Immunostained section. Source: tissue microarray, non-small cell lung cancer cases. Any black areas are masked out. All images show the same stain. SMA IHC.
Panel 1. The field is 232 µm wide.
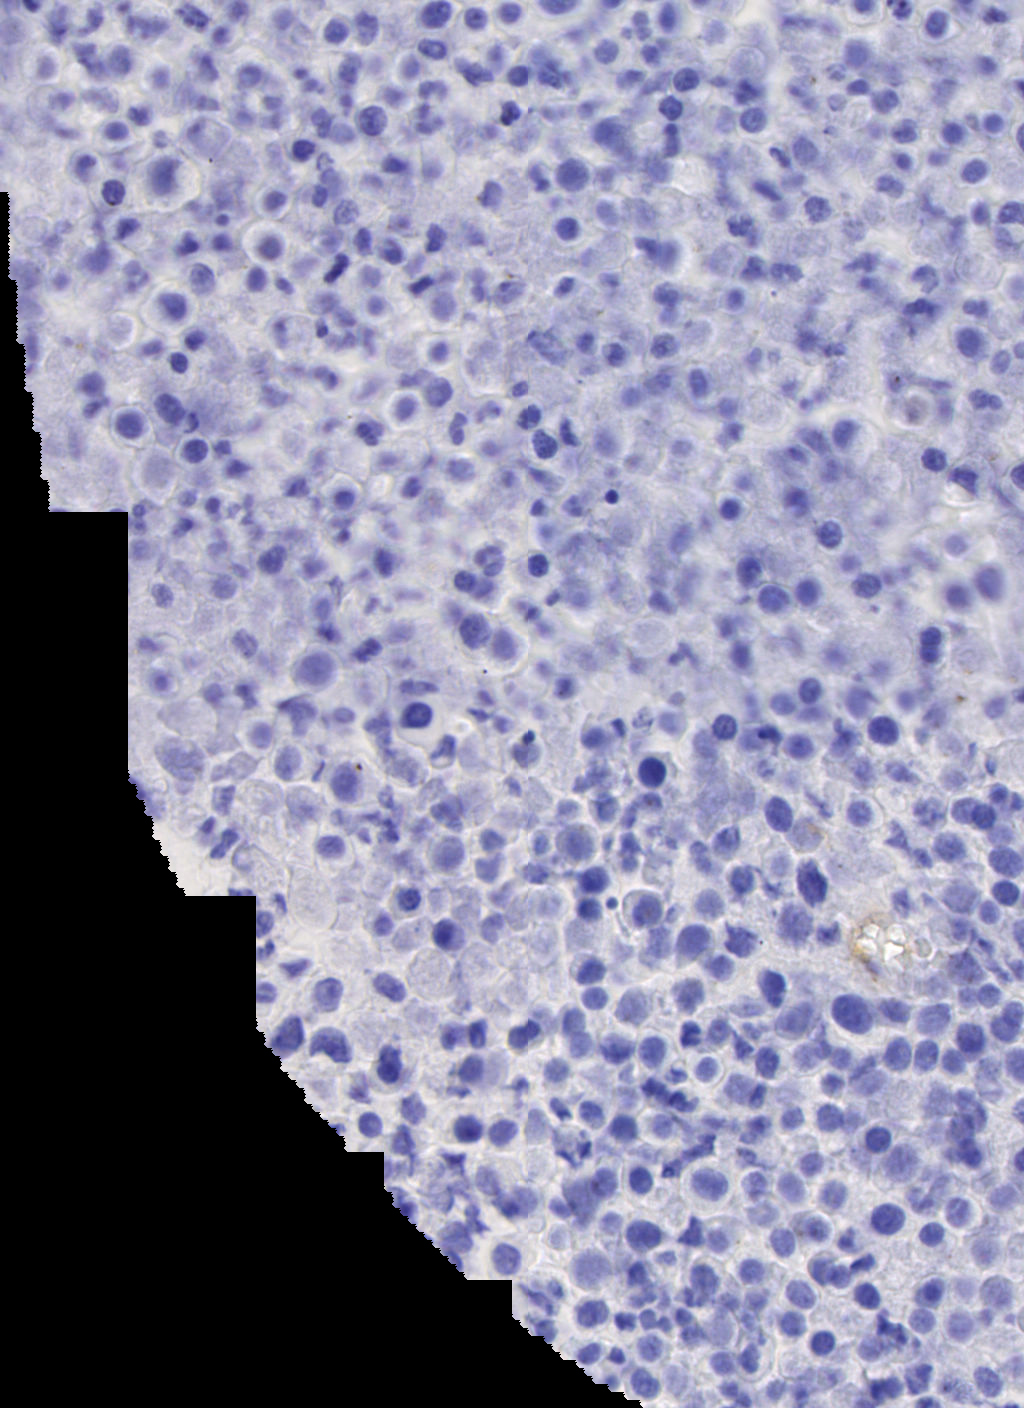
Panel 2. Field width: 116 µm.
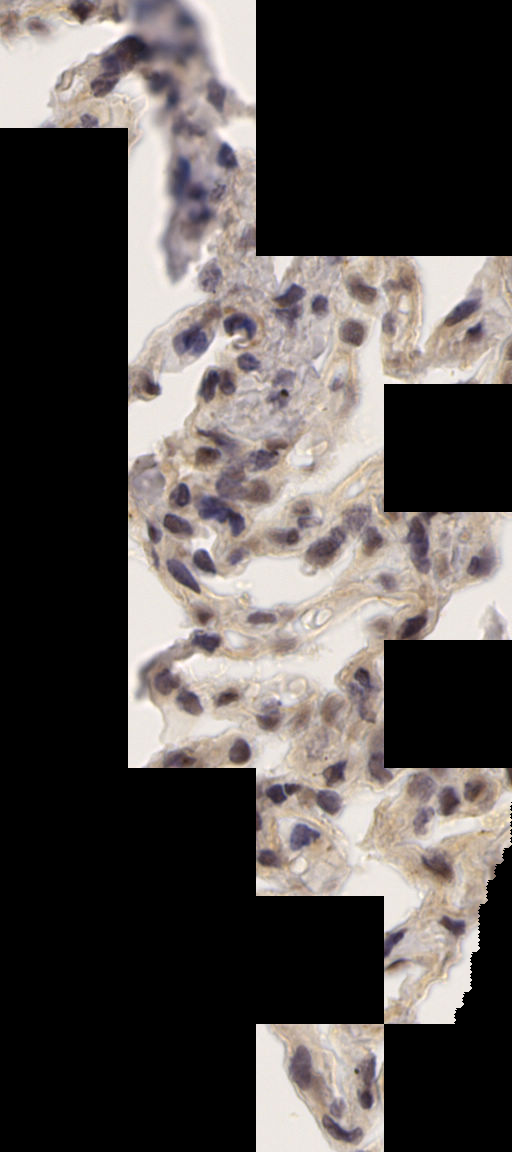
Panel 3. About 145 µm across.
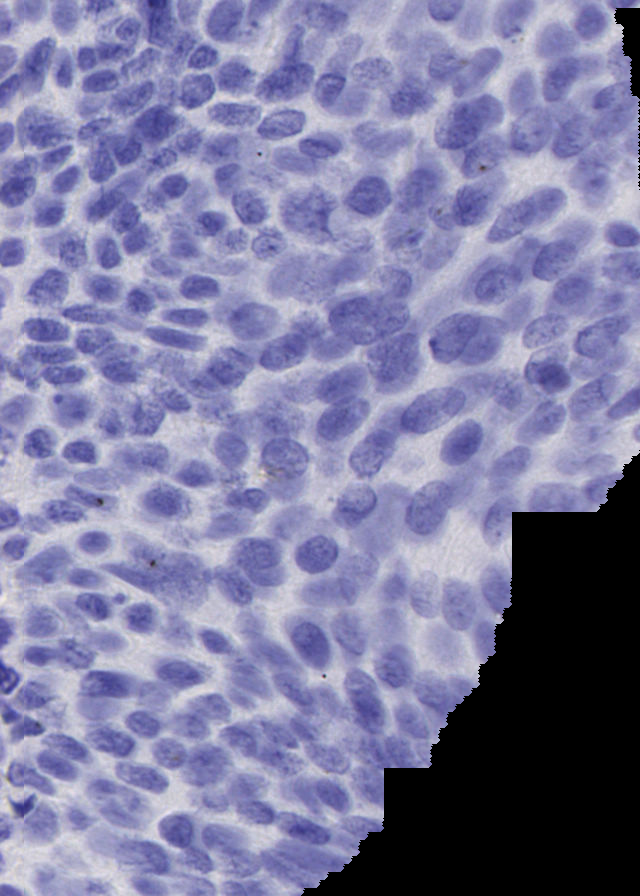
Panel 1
The field consists mainly of tumor tissue.
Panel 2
The field consists mainly of alveoli.
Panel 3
Predominantly tumor tissue.